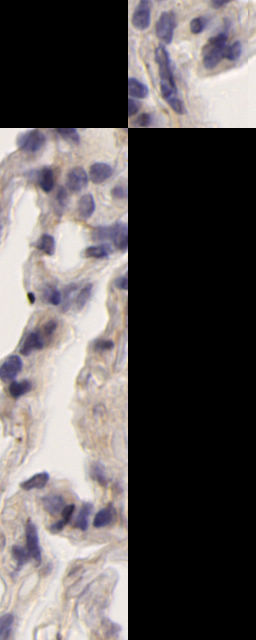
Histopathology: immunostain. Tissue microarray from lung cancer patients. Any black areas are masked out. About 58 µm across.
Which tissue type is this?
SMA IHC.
Alveolar tissue.